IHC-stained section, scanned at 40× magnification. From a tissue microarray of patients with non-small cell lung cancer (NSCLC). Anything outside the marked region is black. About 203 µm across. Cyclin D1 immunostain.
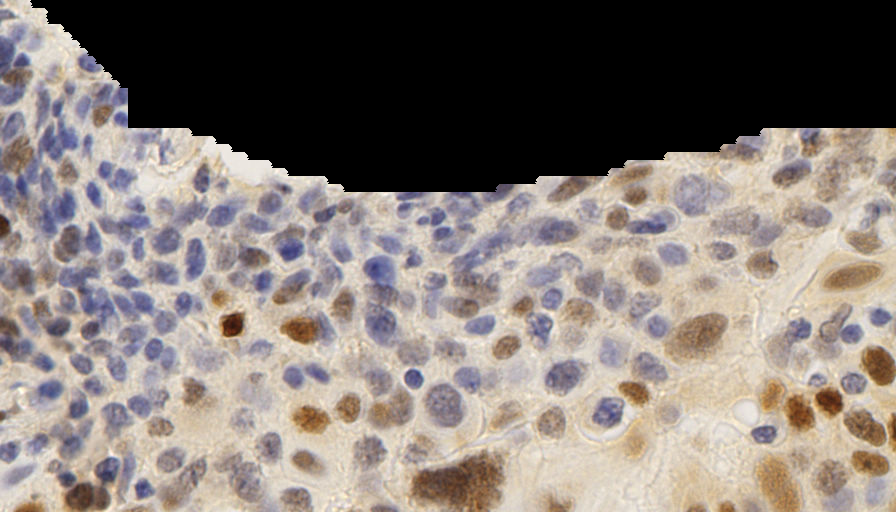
Tissue: tumor